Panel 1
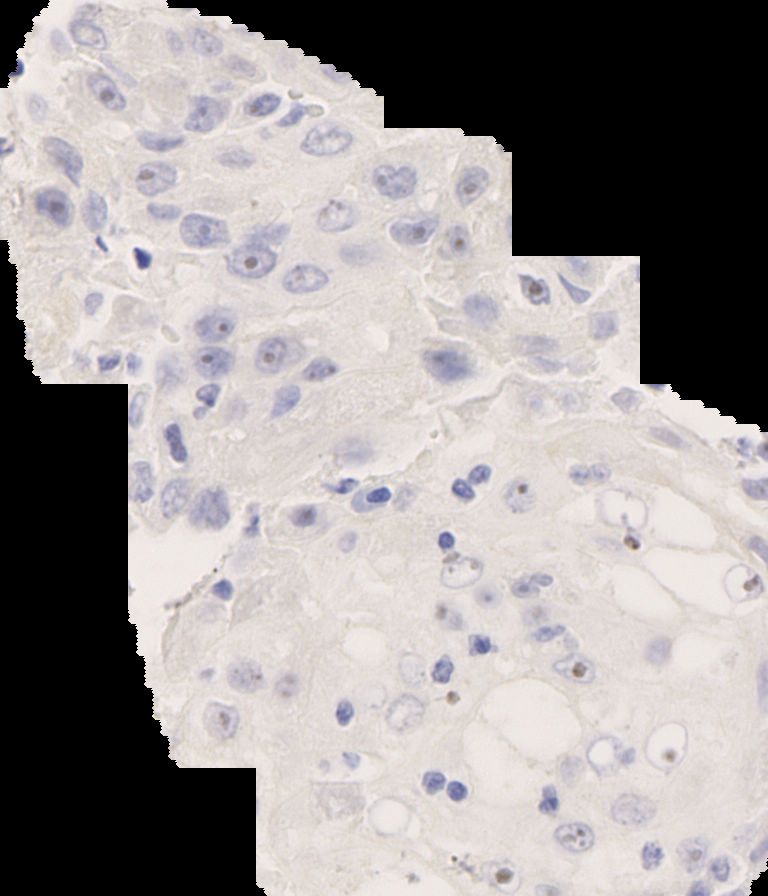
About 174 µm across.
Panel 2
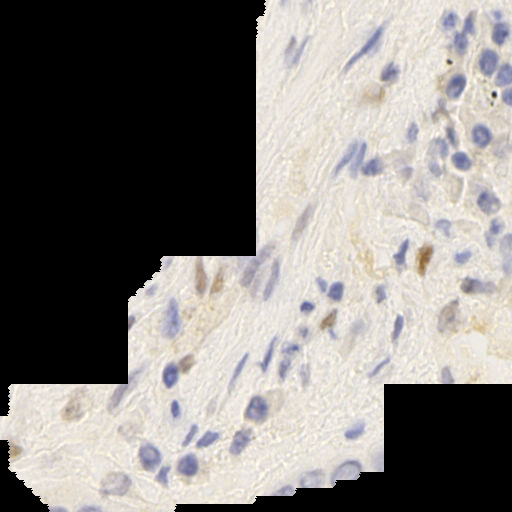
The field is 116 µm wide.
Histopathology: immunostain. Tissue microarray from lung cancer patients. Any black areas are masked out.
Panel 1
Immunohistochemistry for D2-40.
Predominantly tumor cells.
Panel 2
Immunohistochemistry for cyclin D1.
Tissue type: stromal tissue.